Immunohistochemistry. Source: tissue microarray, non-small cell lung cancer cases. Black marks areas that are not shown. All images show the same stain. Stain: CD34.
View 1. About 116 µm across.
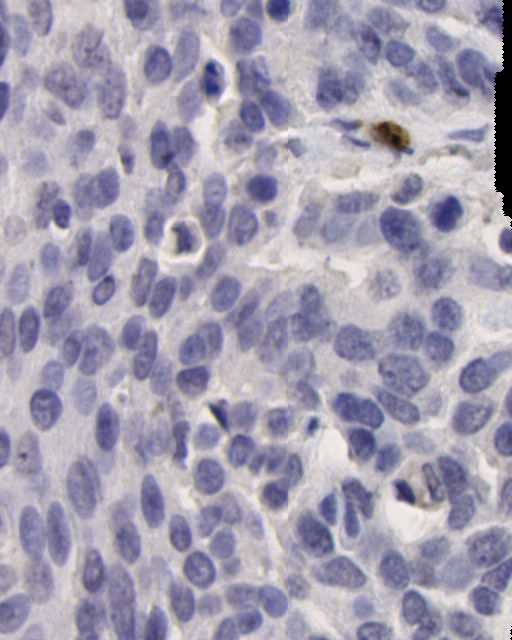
Tissue type: tumor cells.
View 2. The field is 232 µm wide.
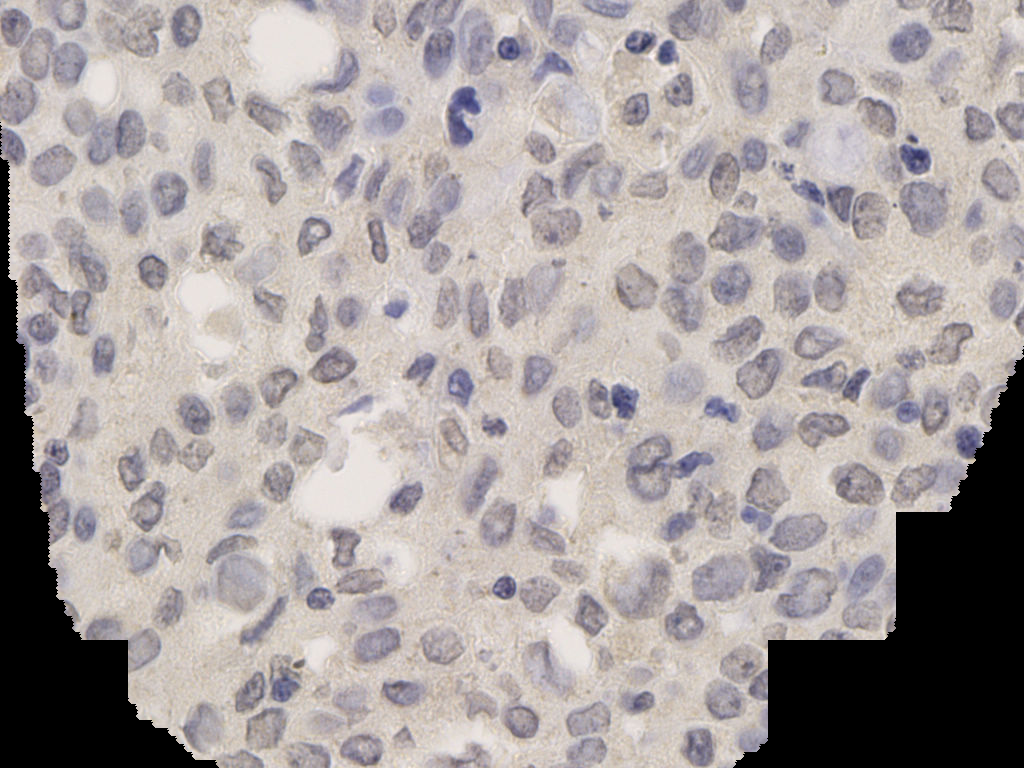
The region was marked as tumor cells.
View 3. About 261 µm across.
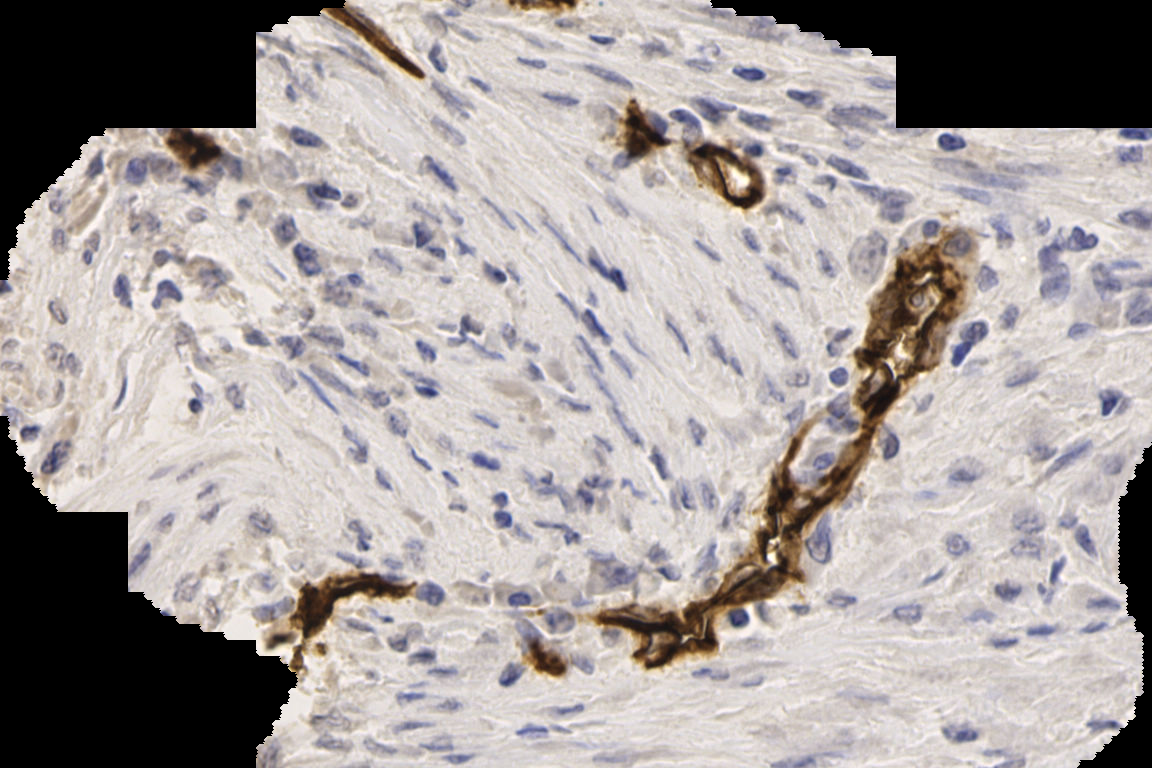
The region was marked as stromal tissue.
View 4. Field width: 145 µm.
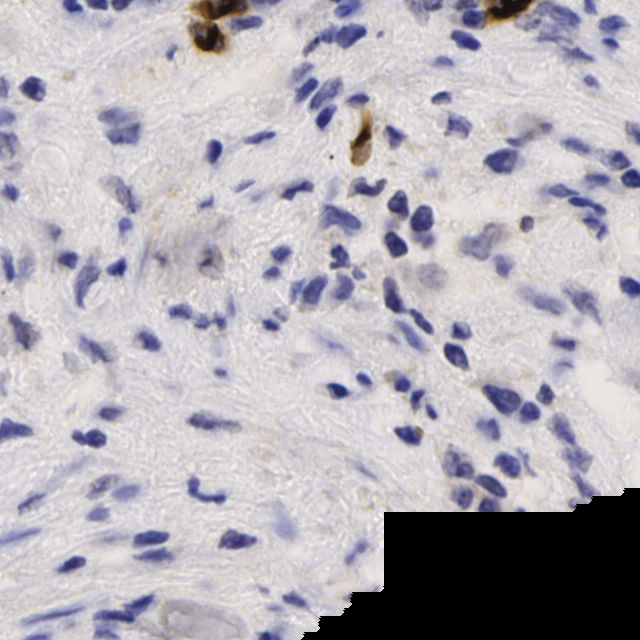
The field consists mainly of stromal tissue.